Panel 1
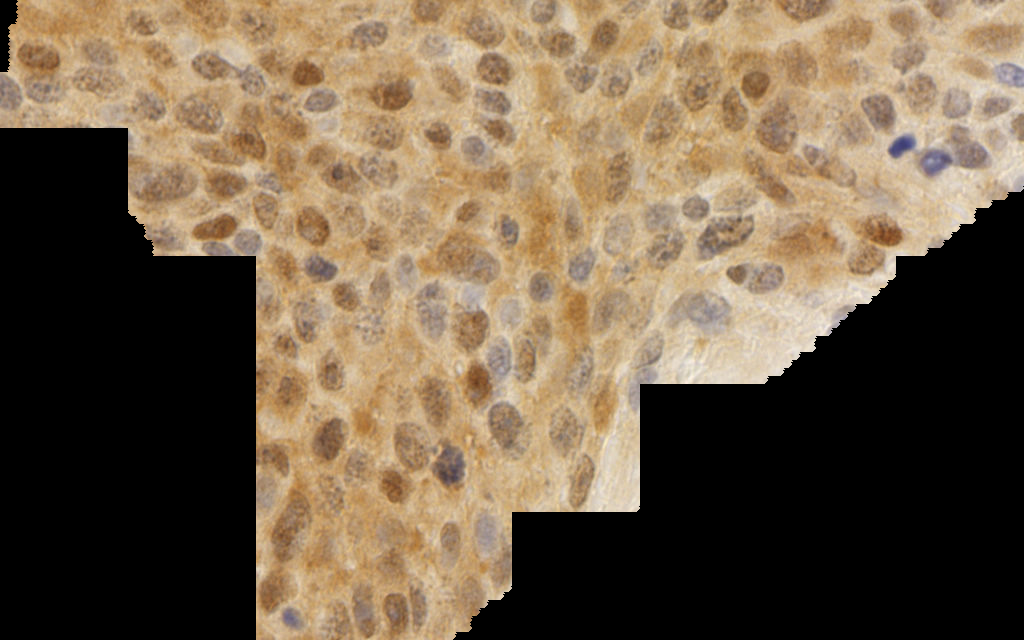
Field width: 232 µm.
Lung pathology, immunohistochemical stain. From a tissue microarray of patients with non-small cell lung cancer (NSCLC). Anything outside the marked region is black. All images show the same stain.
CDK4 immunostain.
Tissue type: tumor tissue.
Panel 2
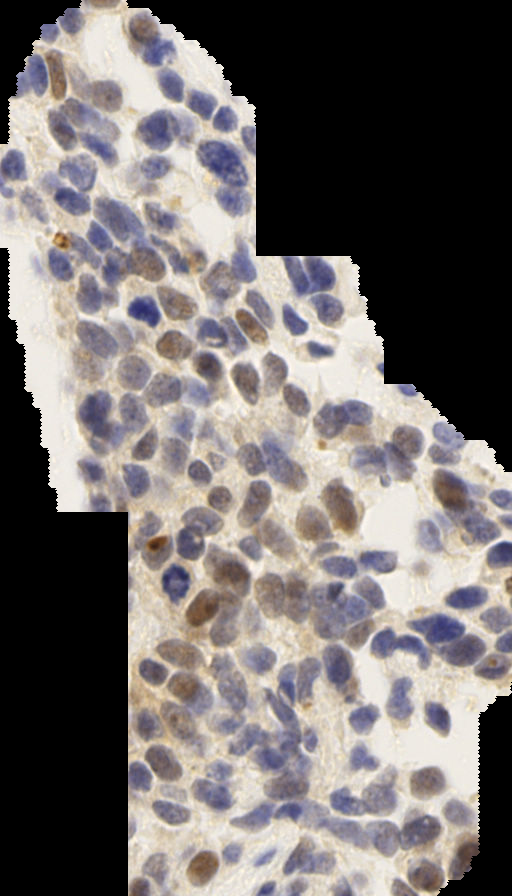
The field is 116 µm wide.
This field shows tumor tissue.
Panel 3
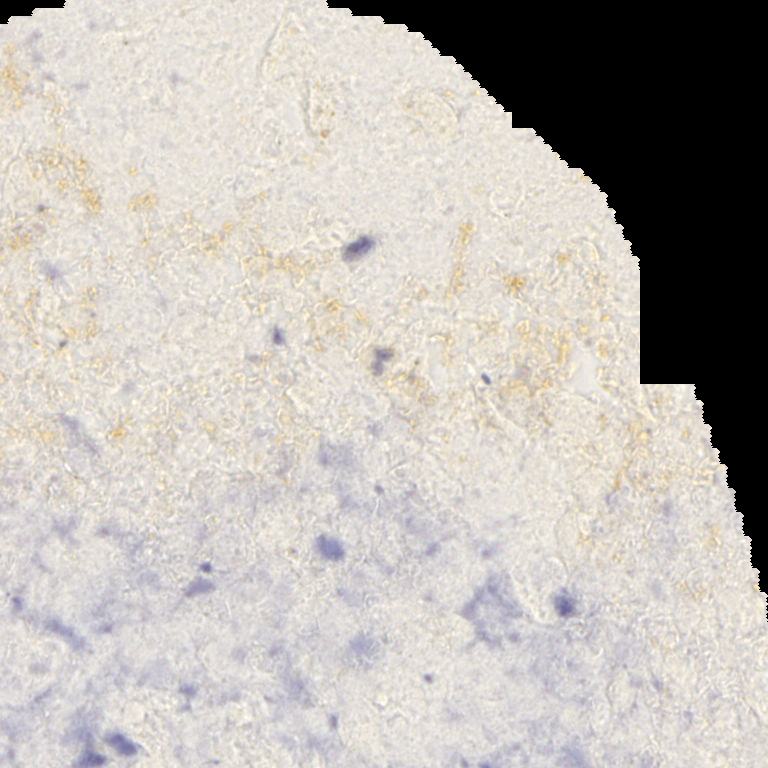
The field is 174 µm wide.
The field consists mainly of necrosis.
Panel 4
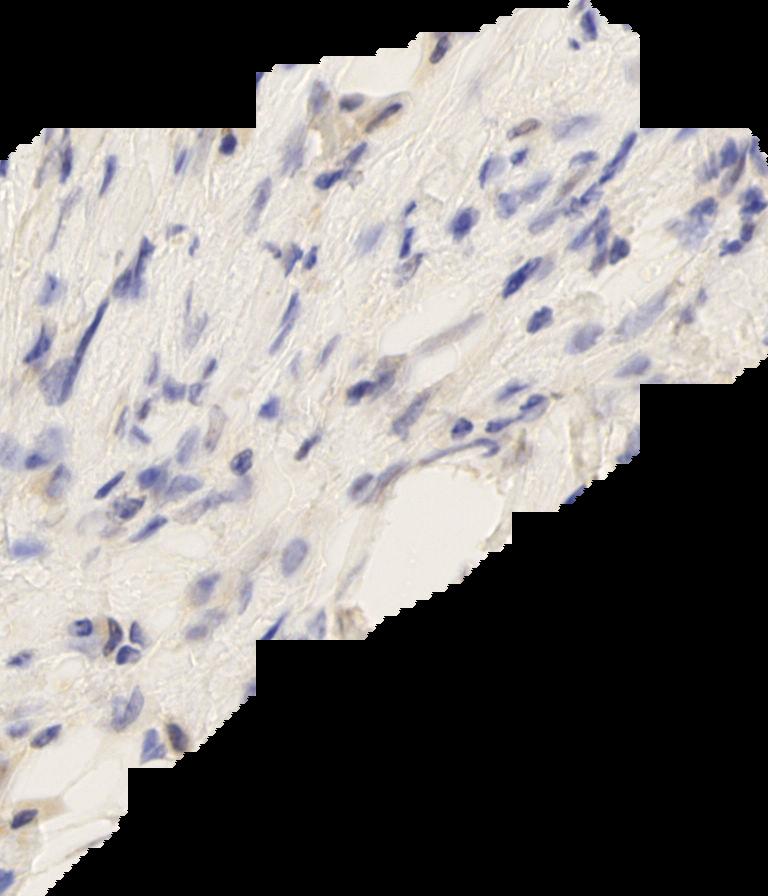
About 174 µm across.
This field shows stromal tissue.